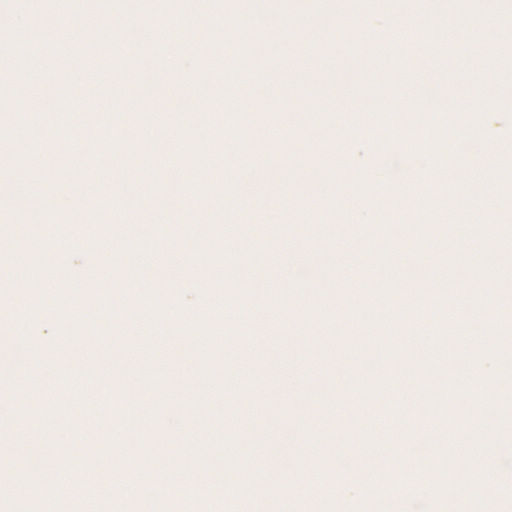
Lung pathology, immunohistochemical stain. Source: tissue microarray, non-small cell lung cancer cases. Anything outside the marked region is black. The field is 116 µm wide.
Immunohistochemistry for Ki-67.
Tissue type: background.